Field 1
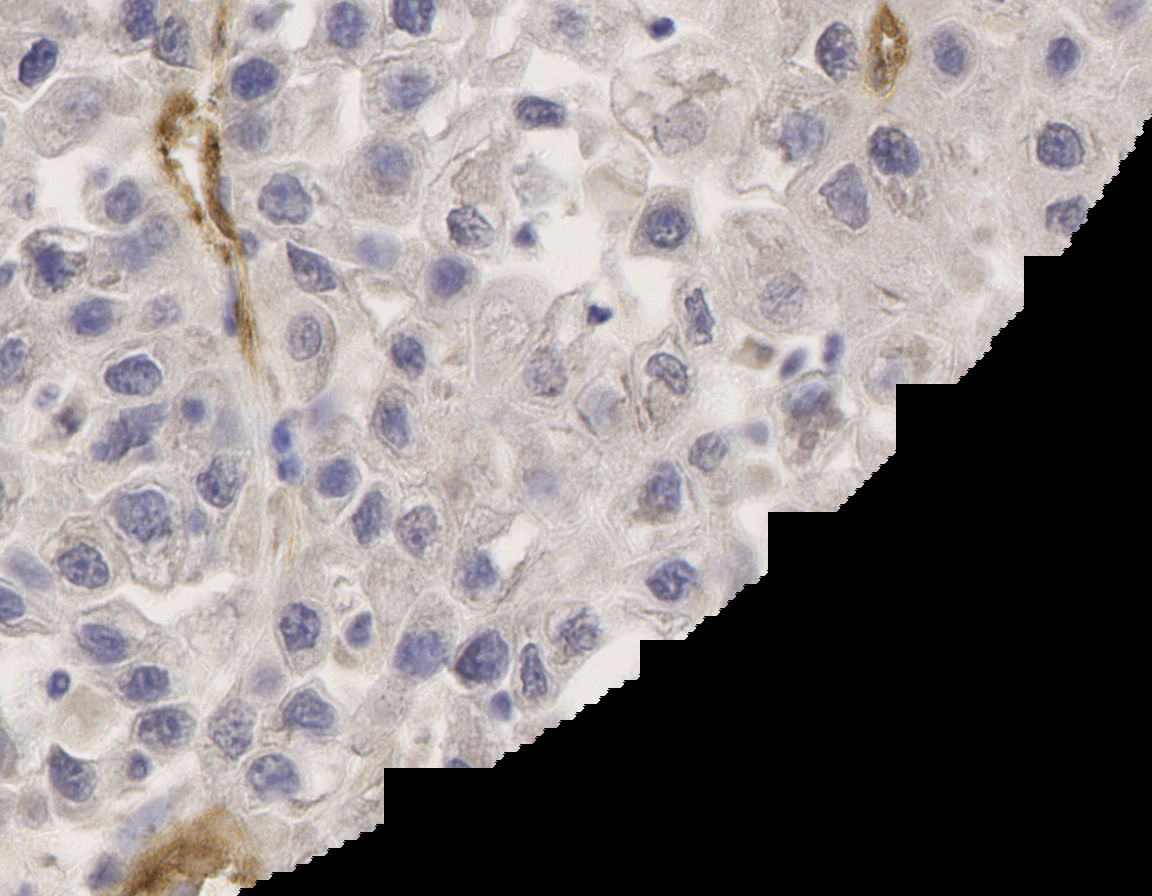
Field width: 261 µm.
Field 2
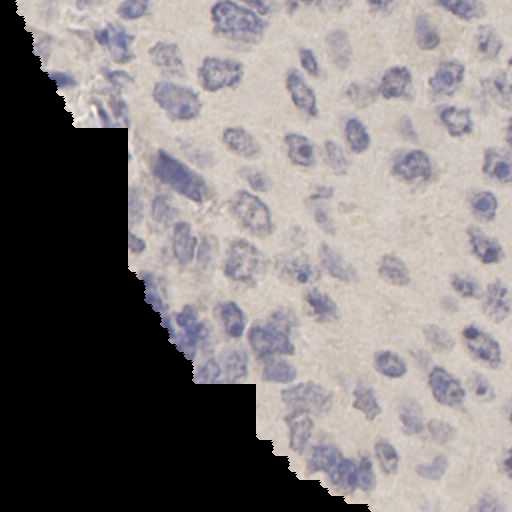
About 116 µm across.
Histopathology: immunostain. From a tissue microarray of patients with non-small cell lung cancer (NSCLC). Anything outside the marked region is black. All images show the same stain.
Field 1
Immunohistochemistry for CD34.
This field shows tumor.
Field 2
Tissue type: tumor.